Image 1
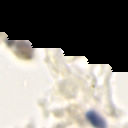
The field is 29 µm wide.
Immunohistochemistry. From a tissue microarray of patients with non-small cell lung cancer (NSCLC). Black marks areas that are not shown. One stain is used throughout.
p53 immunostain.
The region was marked as alveolar tissue.
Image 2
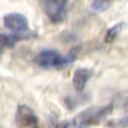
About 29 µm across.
The field consists mainly of alveolar tissue.